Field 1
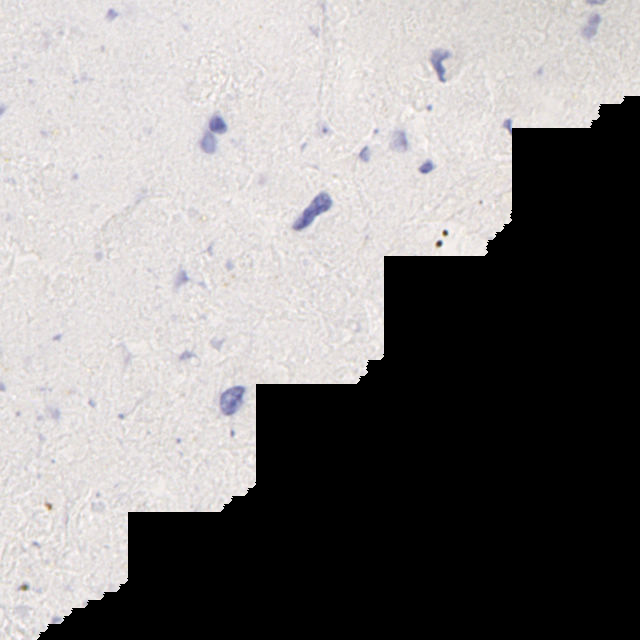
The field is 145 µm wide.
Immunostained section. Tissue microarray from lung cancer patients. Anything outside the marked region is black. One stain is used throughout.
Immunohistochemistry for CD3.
{"tissue": "necrosis"}
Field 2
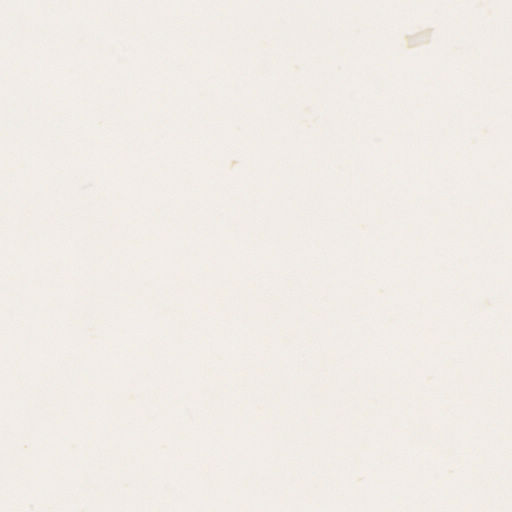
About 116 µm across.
{"tissue": "background"}